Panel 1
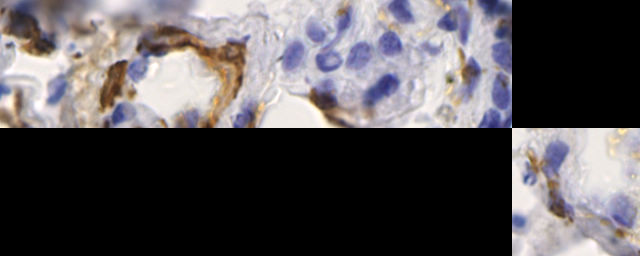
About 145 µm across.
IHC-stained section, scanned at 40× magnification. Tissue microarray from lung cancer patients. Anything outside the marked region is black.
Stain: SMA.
Tissue type: alveoli.
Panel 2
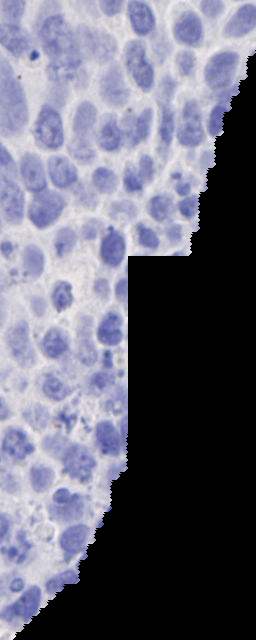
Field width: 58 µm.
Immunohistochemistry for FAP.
Tumor tissue.